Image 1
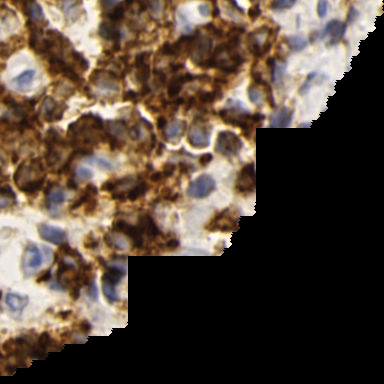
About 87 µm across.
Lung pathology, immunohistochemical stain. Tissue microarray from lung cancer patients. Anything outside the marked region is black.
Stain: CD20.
Immune cells.
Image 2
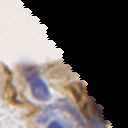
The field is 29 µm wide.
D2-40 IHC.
The region was marked as alveolar tissue.
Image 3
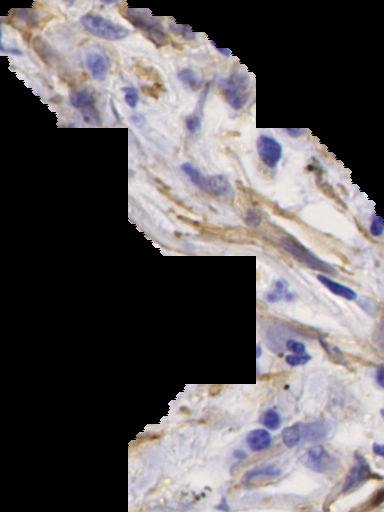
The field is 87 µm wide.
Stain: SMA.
Stromal tissue.
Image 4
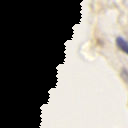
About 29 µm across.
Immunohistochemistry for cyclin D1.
Alveolar tissue.
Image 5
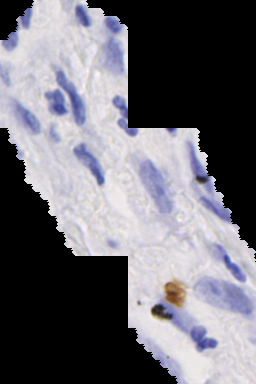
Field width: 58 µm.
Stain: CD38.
The region was marked as stromal tissue.
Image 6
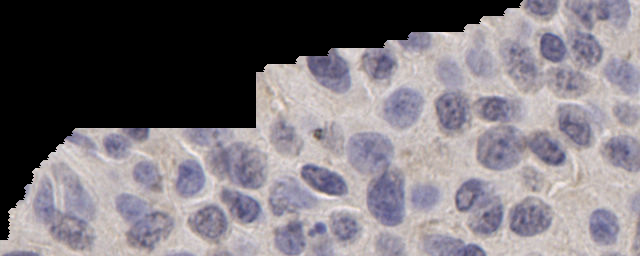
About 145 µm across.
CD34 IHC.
The field consists mainly of tumor cells.